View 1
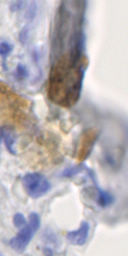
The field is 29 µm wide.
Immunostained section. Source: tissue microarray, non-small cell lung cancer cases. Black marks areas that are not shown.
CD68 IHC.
The field consists mainly of alveolar tissue.
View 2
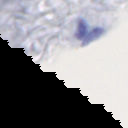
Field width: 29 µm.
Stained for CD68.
Alveolar tissue.